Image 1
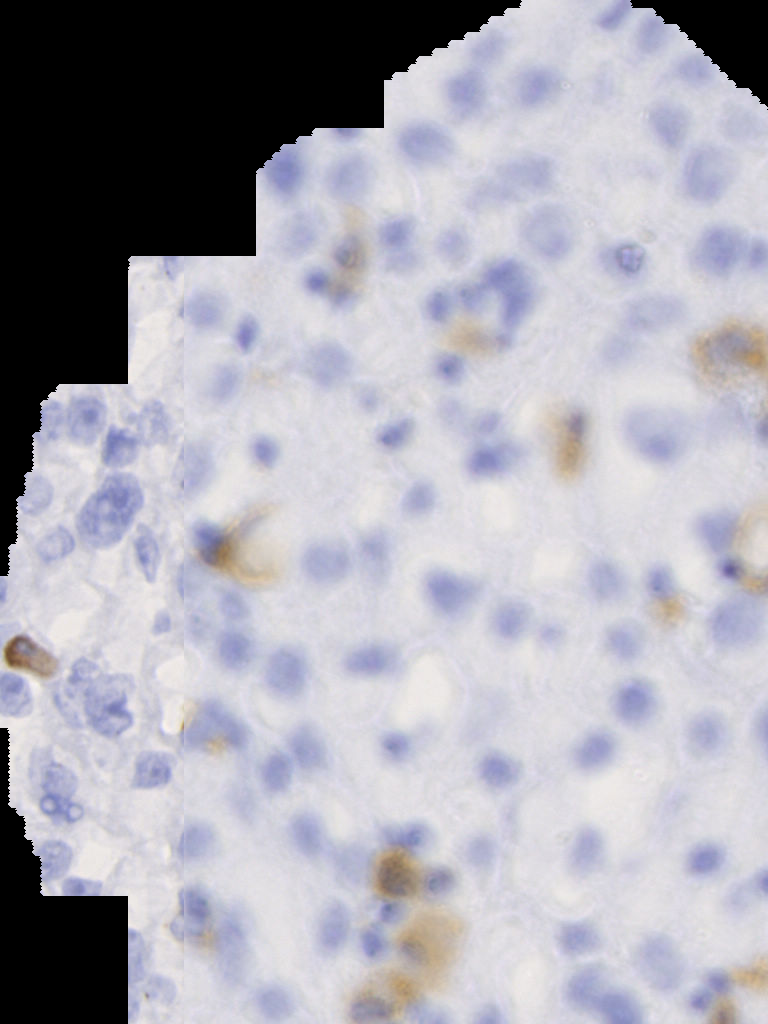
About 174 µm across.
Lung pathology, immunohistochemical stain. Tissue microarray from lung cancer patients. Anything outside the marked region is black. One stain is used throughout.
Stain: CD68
Tissue: tumor
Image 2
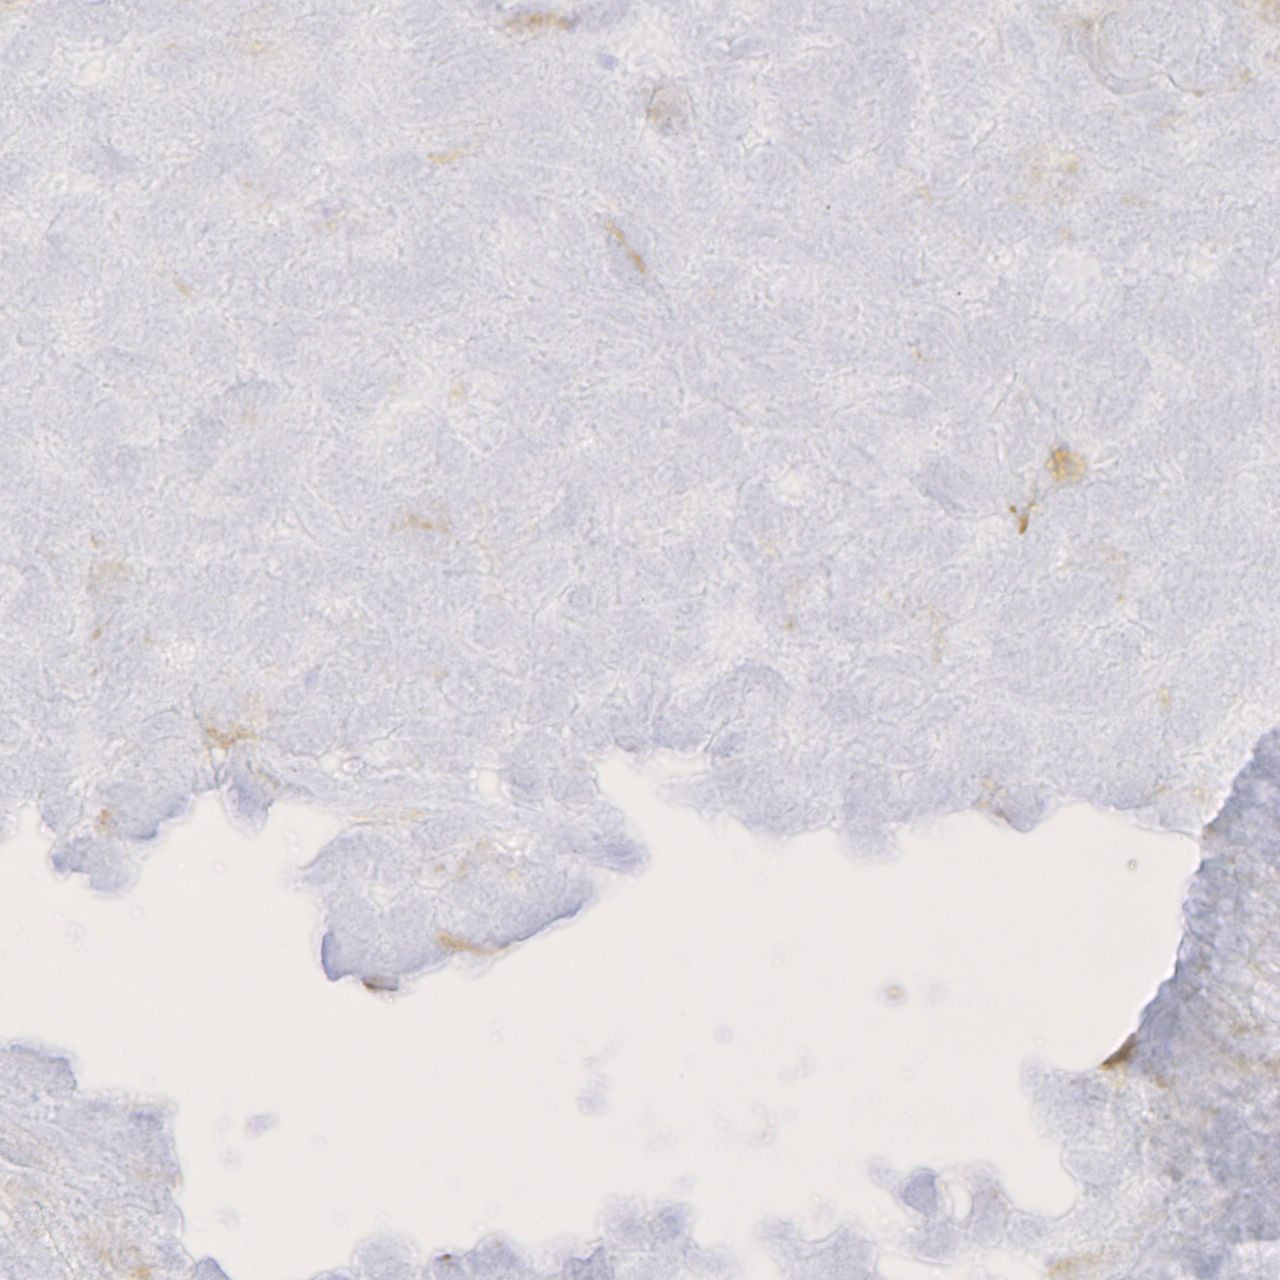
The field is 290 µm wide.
Tissue: necrosis
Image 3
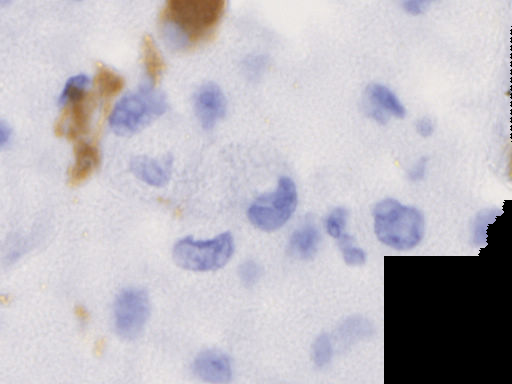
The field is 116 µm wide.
Tissue: tumor